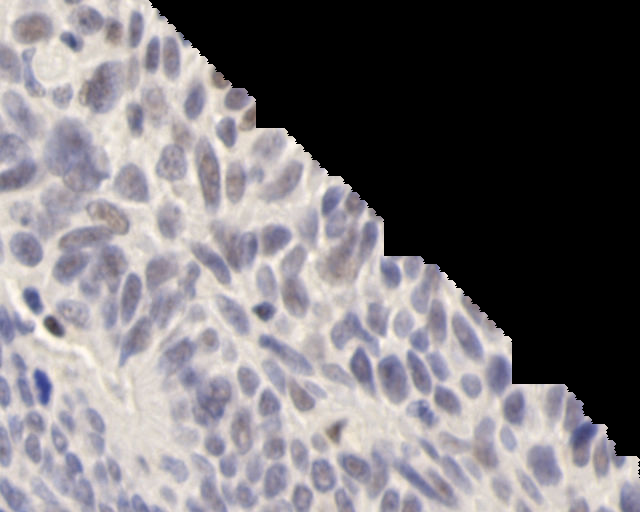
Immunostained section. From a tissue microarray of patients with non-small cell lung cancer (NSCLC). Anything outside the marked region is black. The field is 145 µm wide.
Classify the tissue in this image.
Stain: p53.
Tumor tissue.